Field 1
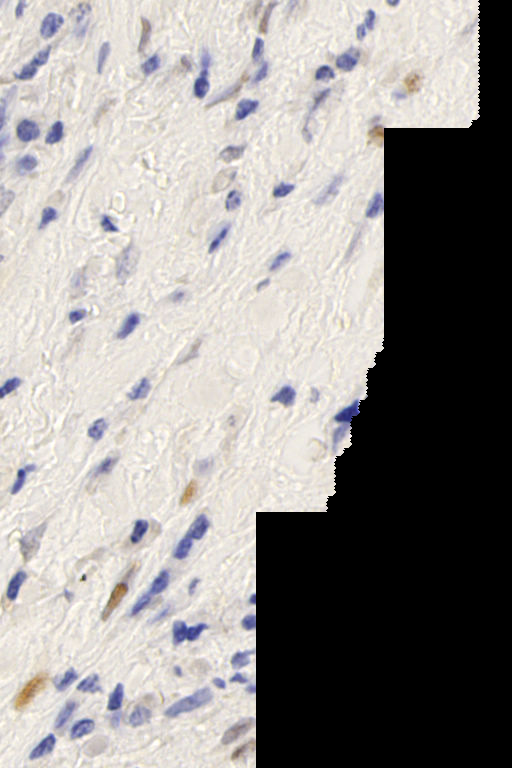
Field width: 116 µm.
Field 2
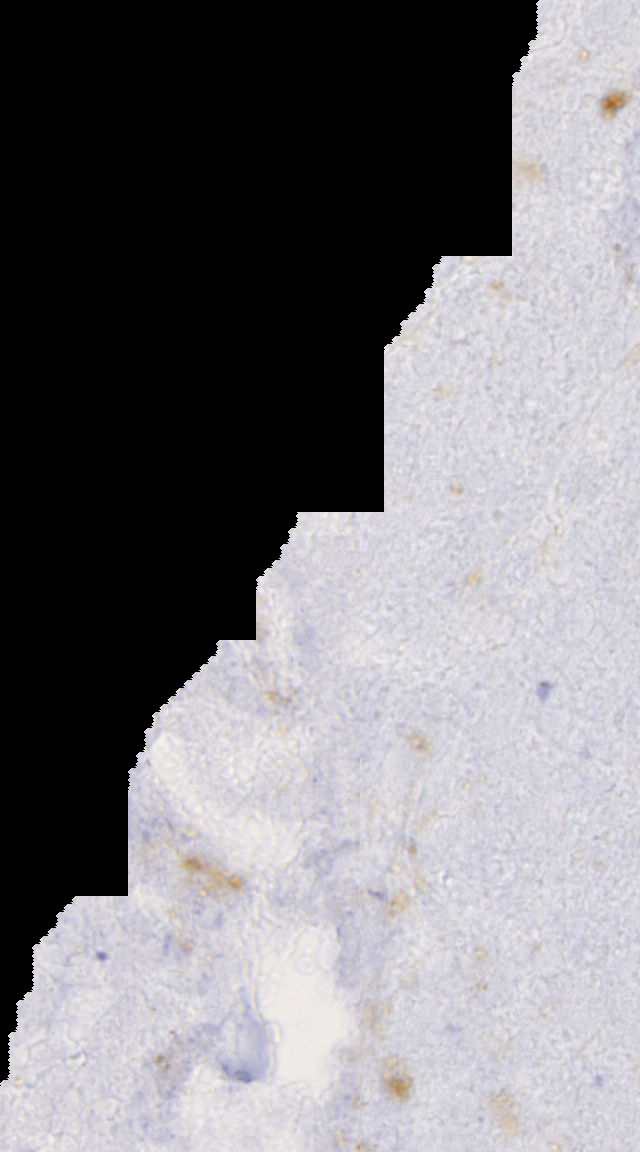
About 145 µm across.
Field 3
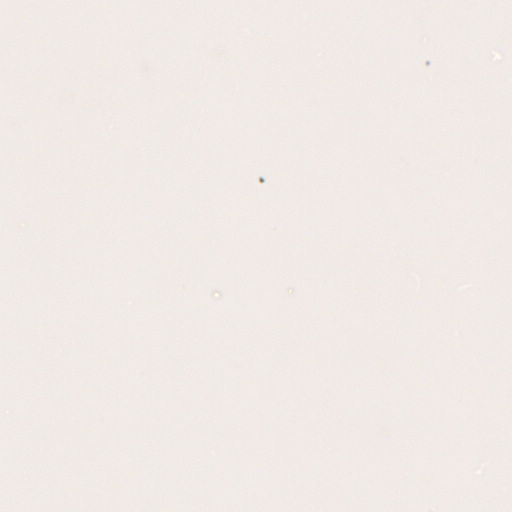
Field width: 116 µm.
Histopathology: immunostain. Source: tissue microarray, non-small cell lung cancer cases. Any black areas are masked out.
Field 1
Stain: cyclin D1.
Tissue type: stroma.
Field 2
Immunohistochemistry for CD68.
Necrosis.
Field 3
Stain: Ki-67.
Labeled "background".